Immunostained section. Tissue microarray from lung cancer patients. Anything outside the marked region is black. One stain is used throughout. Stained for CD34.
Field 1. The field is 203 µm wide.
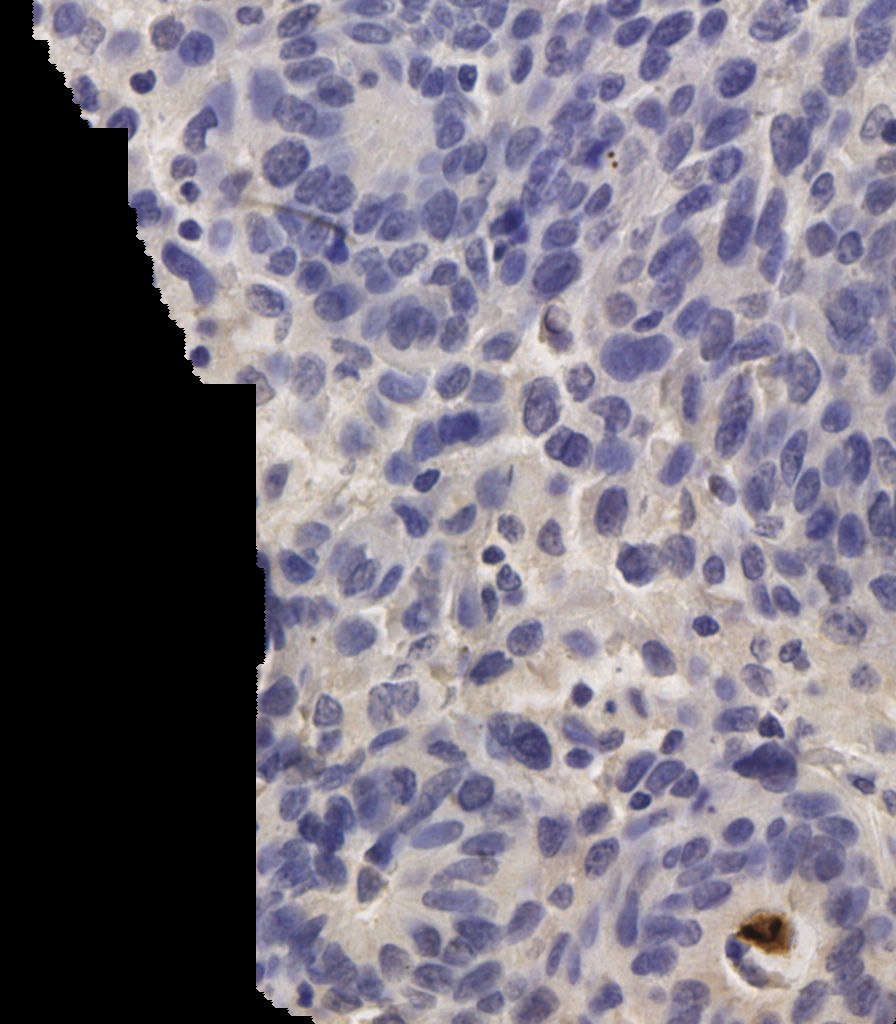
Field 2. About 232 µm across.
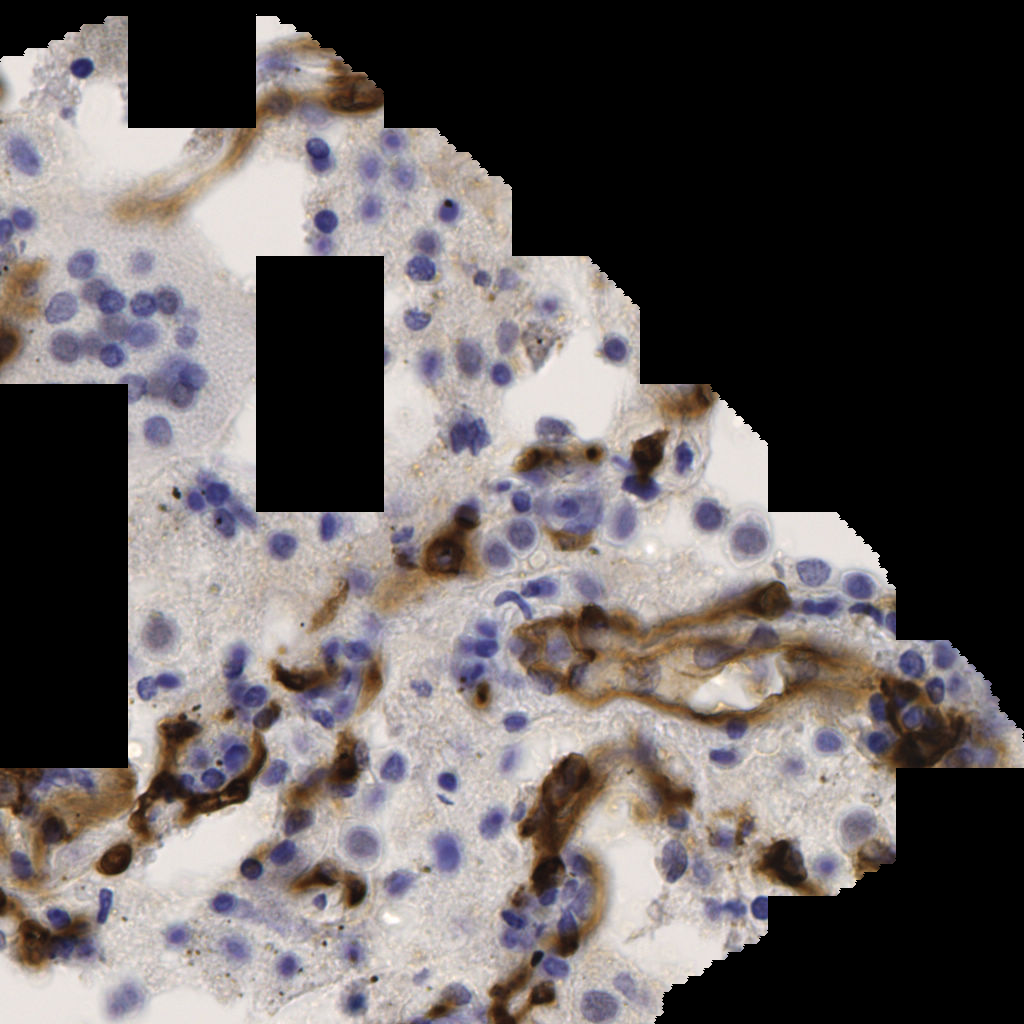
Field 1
Predominantly tumor cells.
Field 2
Predominantly alveoli.